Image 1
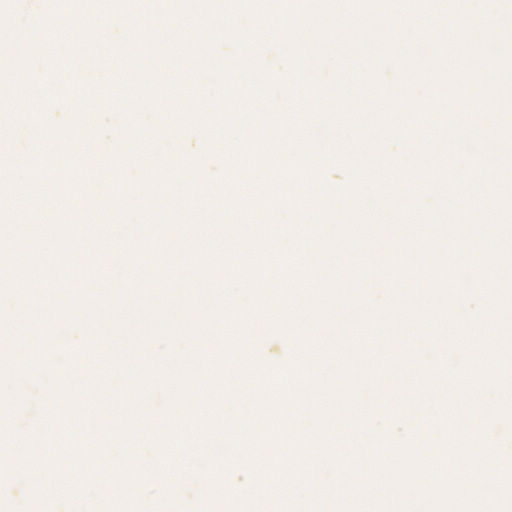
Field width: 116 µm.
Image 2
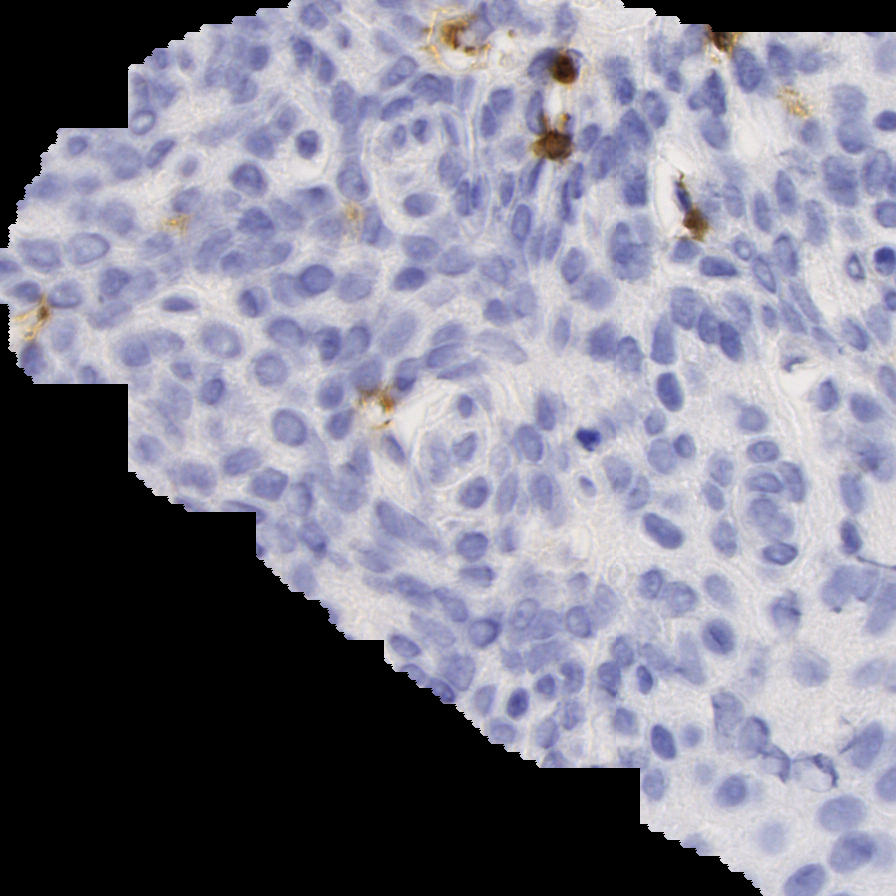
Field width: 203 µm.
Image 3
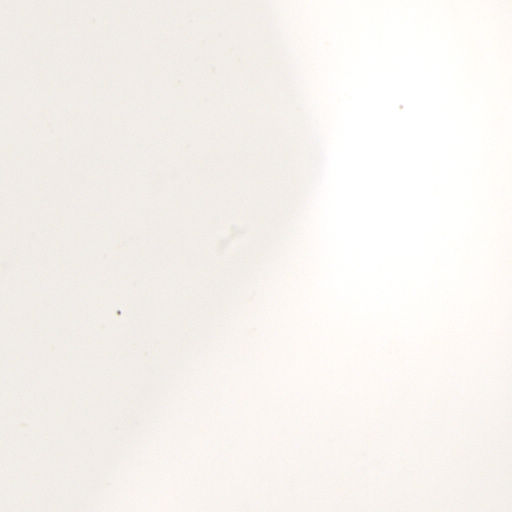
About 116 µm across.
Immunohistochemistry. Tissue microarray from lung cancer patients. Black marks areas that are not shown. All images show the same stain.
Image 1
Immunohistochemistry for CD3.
Labeled "background".
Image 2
Predominantly tumor cells.
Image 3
Background.